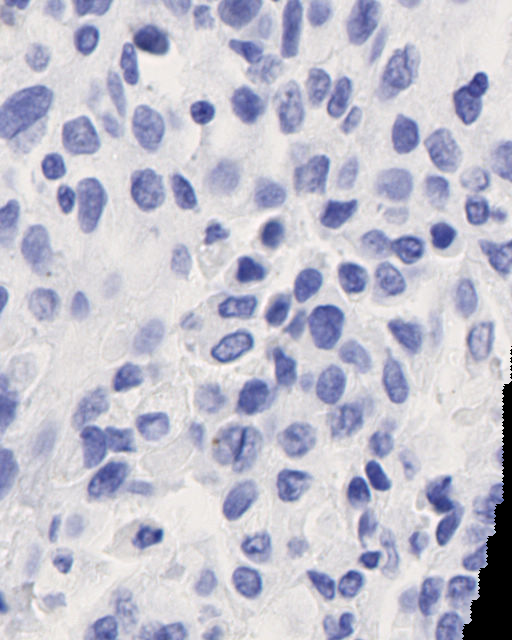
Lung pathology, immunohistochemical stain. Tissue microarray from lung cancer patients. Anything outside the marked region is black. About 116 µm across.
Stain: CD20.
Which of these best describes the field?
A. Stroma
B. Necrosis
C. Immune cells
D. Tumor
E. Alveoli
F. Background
D. Tumor